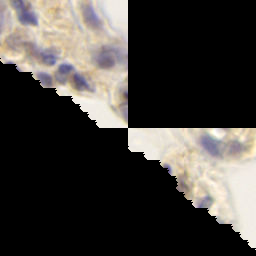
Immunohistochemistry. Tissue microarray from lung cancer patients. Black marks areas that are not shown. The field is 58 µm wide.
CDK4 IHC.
The region was marked as alveoli.